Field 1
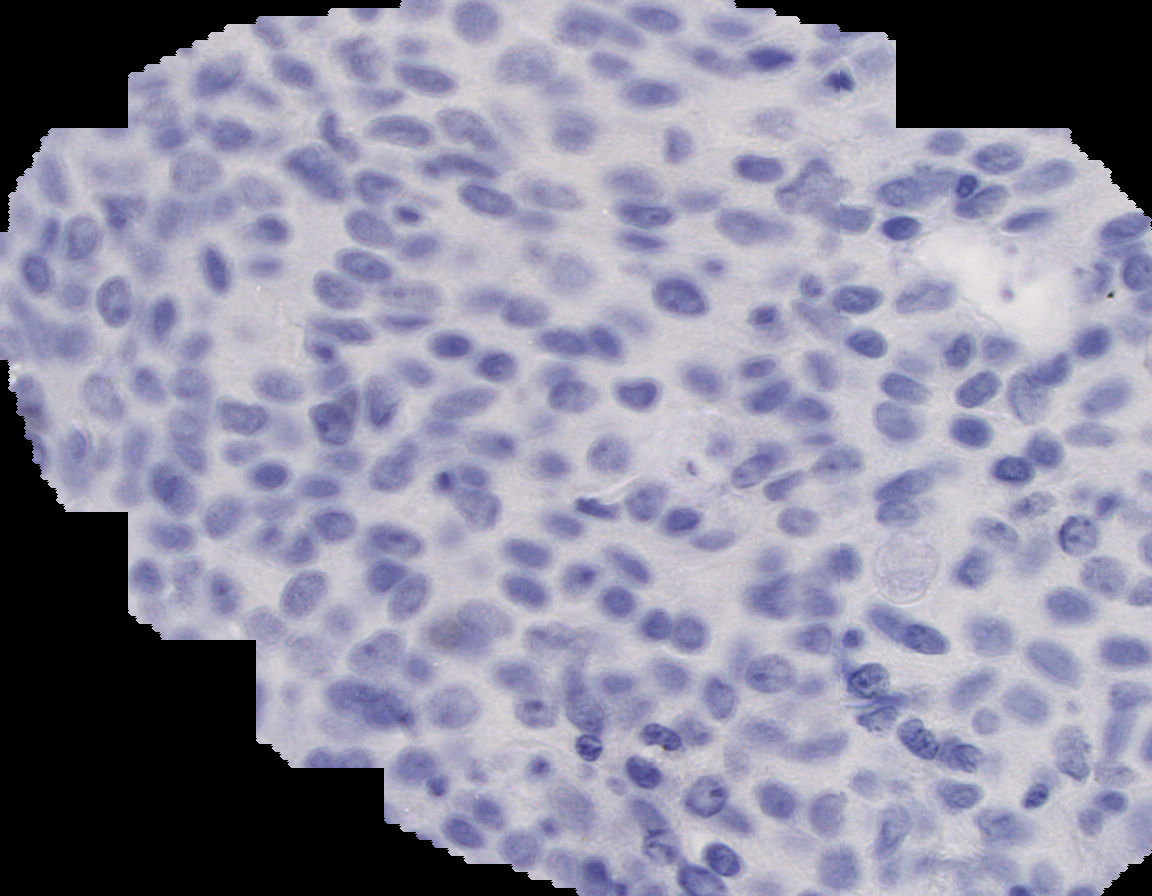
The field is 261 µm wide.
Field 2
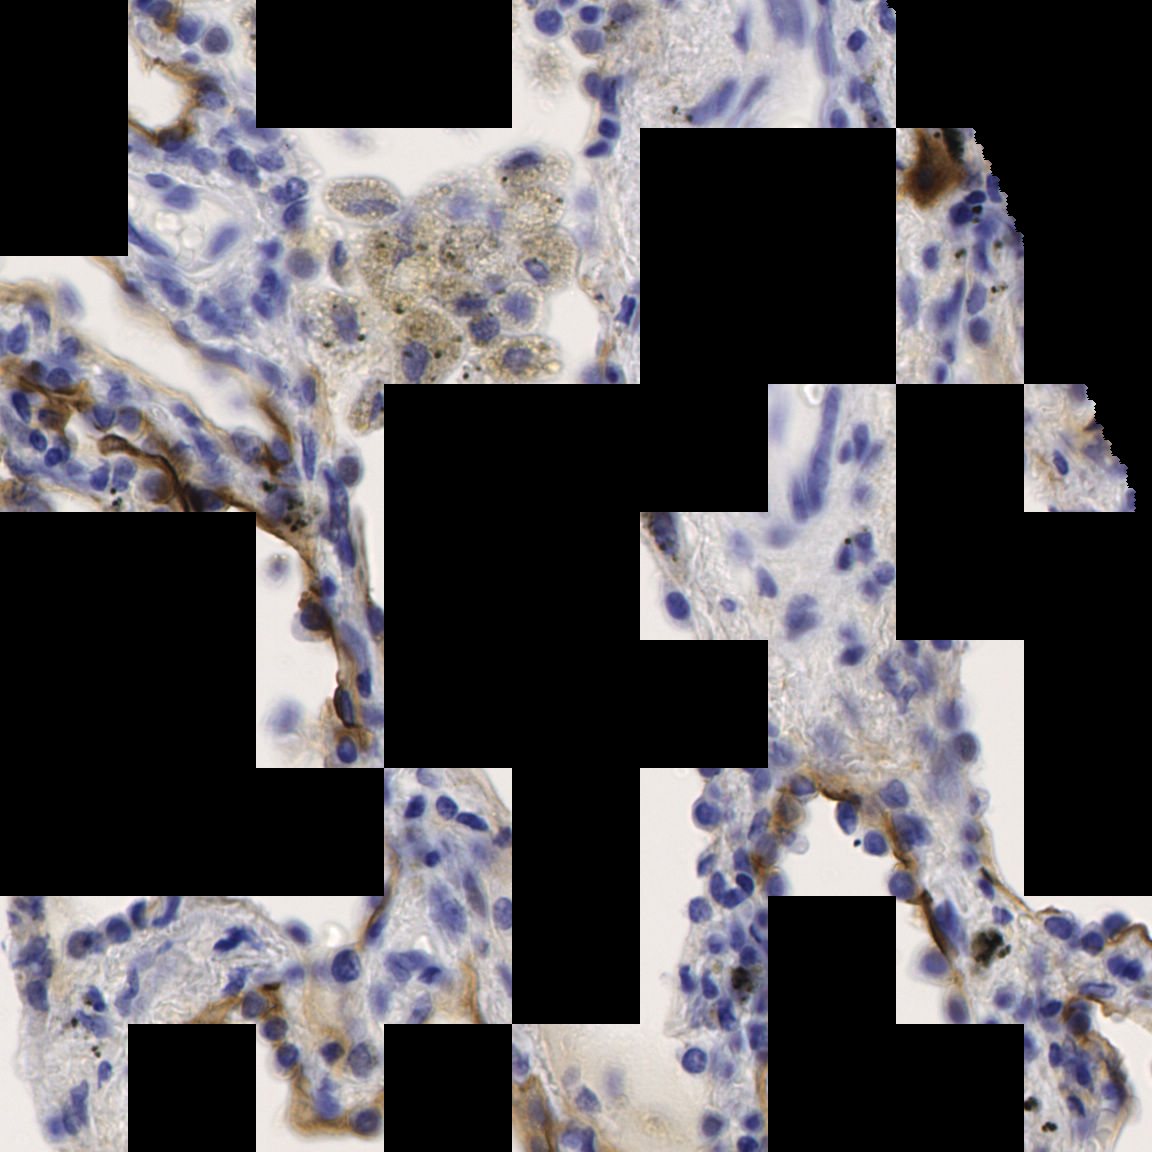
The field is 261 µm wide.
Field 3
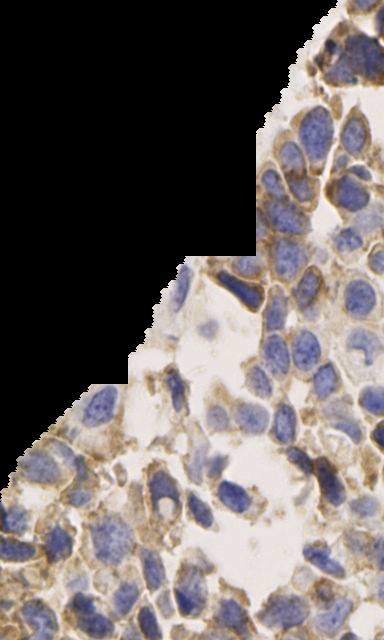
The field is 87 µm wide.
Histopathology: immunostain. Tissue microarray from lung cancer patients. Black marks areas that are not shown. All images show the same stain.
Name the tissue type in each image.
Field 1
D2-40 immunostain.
Tumor cells.
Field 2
Alveoli.
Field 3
Tumor cells.